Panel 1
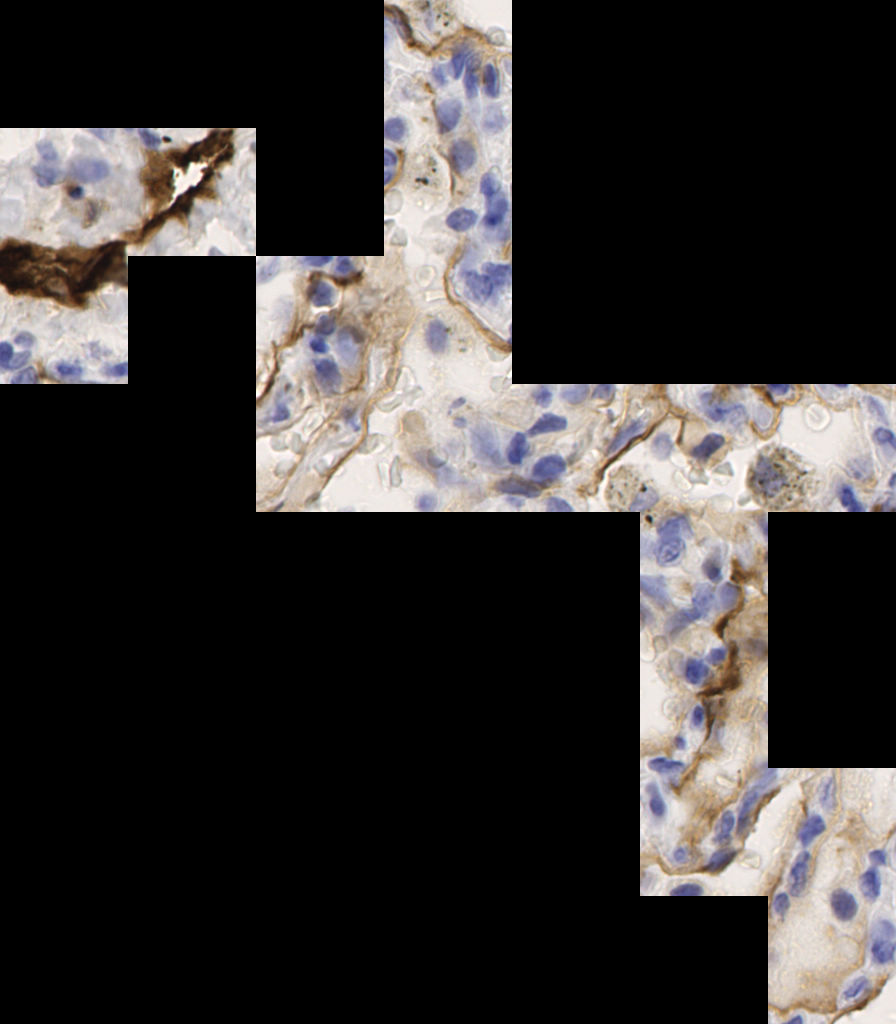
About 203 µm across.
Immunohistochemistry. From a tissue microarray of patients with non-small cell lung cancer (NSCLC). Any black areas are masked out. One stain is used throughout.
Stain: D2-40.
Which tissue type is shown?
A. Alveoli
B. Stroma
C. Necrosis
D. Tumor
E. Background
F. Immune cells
A. Alveoli
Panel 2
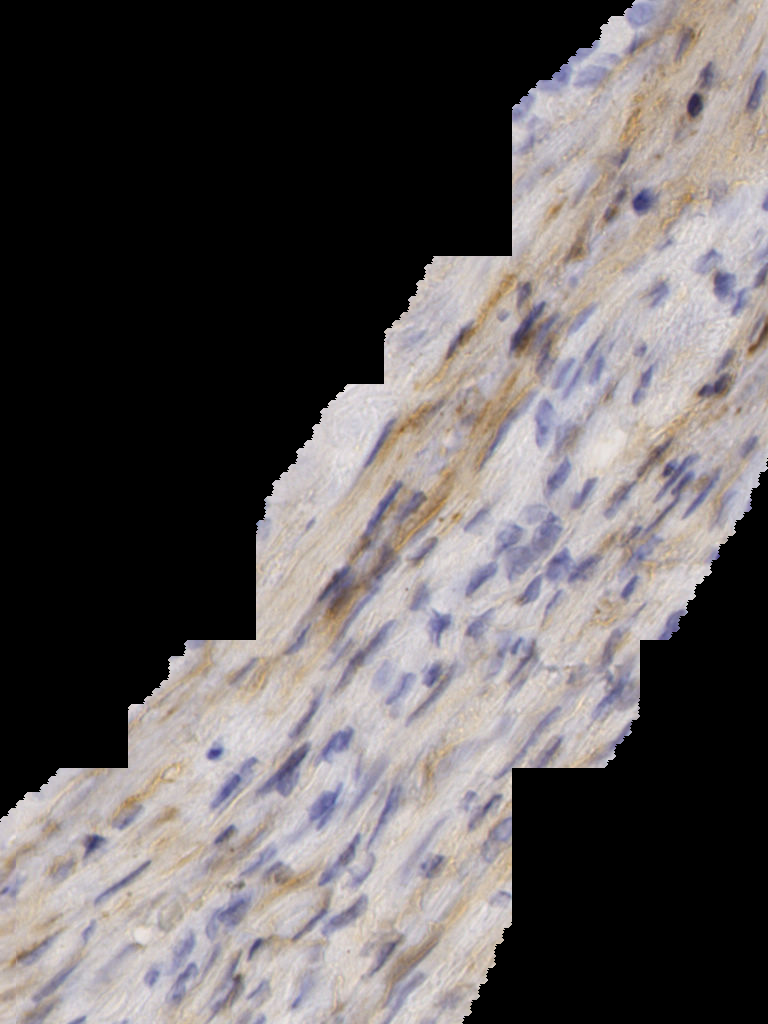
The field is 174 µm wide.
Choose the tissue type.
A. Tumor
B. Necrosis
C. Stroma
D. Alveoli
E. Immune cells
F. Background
C. Stroma